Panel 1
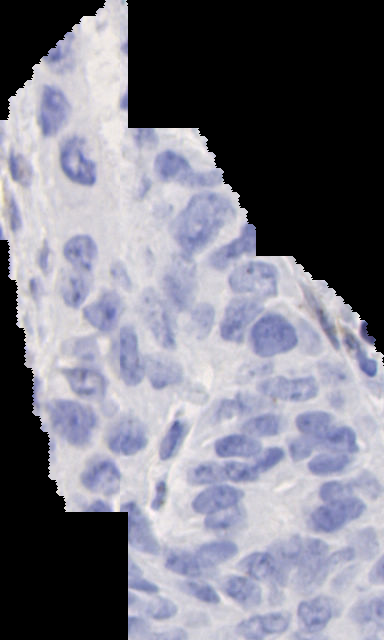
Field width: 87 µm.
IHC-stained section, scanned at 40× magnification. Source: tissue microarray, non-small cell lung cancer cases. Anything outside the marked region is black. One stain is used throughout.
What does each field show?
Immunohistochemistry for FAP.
Tumor tissue.
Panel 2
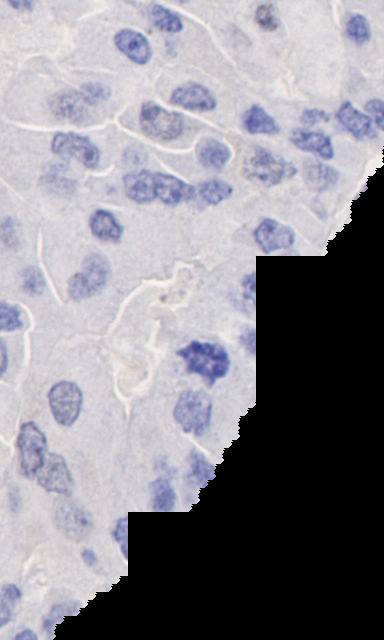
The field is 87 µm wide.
Tumor tissue.
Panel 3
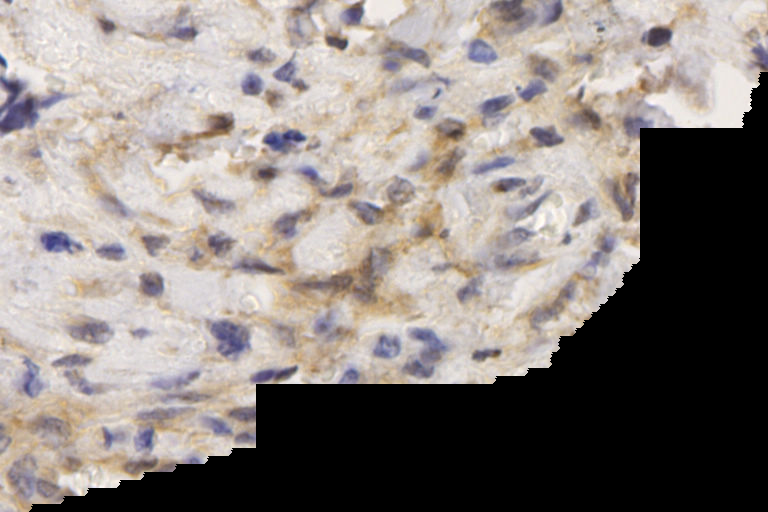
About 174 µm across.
Stromal tissue.